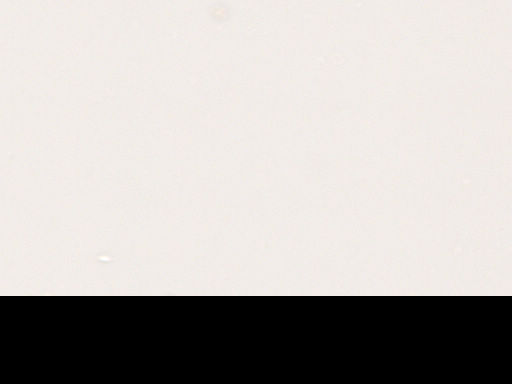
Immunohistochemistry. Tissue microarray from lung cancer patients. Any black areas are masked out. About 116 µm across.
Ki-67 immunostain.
{"tissue": "background"}